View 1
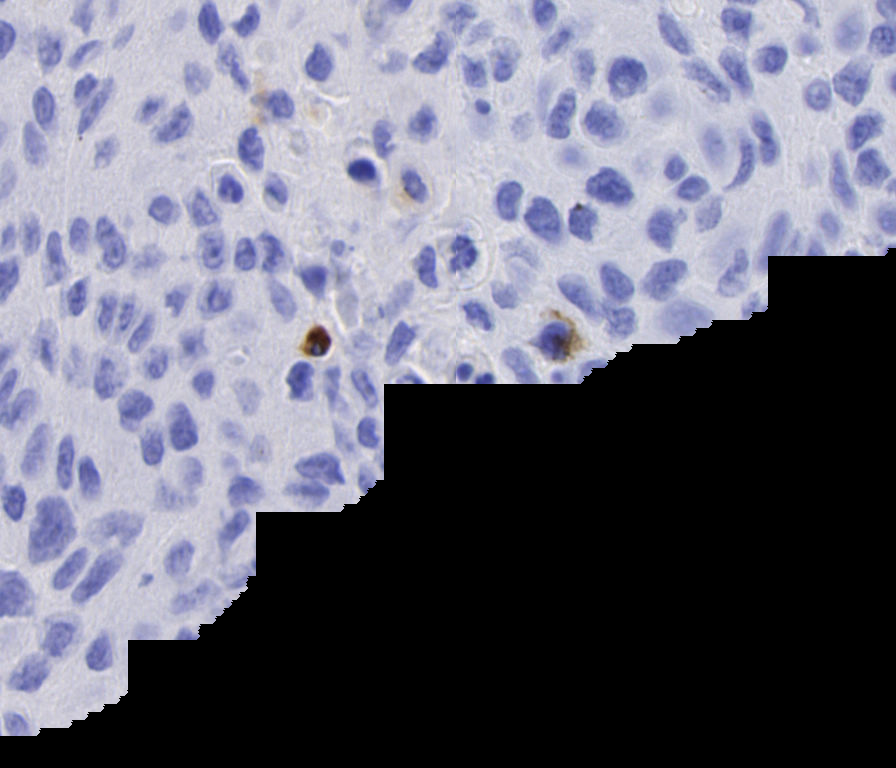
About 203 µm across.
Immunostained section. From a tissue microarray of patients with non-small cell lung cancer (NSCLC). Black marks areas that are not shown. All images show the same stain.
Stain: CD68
Tissue: tumor
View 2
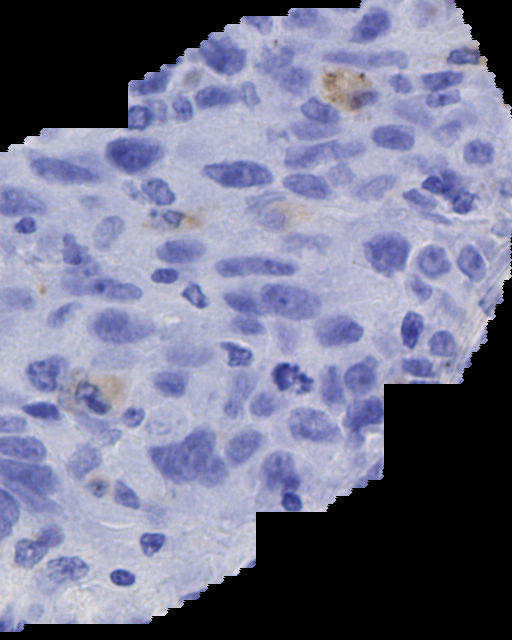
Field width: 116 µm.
Tissue: tumor